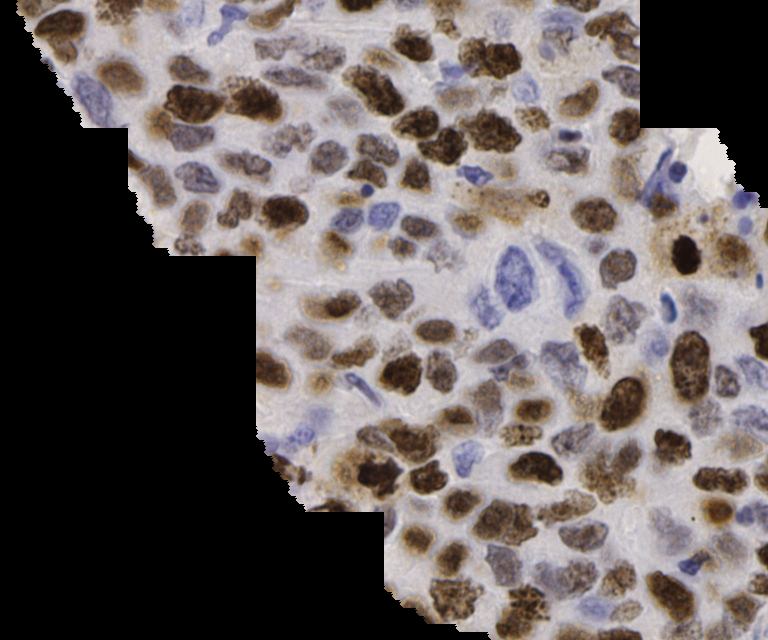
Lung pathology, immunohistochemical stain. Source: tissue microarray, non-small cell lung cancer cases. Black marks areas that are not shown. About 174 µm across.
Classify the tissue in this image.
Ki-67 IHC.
Tumor cells.